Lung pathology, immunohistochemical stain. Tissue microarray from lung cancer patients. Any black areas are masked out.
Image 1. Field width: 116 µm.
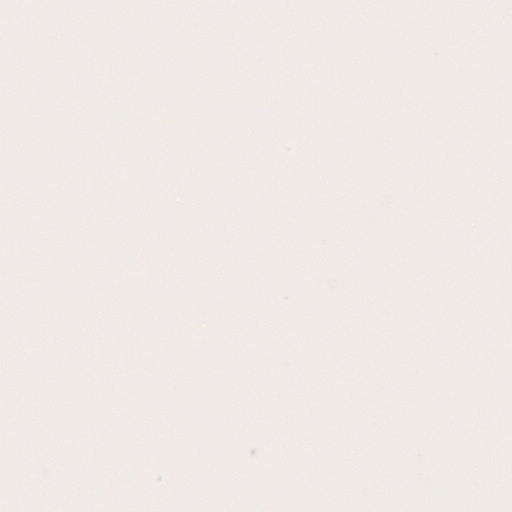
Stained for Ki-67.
Labeled "background".
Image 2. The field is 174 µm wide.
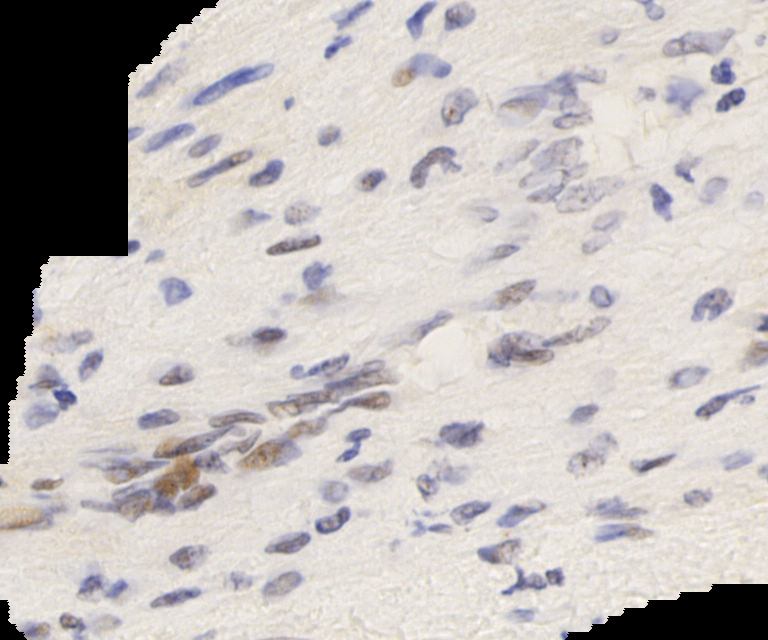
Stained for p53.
This field shows stroma.
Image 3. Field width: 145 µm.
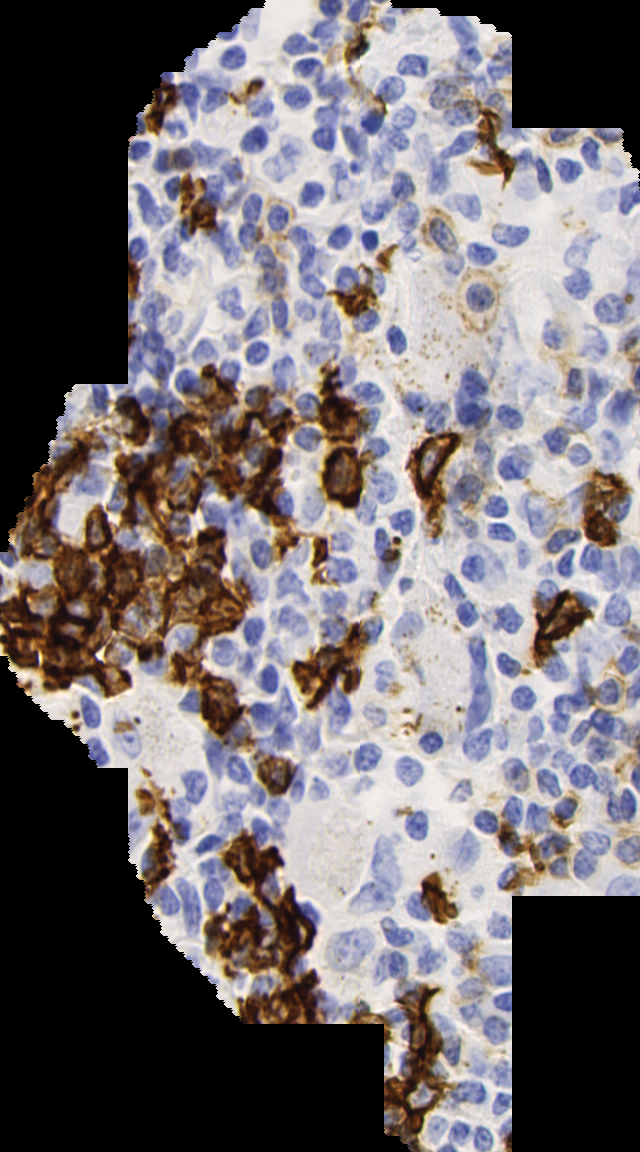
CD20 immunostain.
Tissue type: immune cells.
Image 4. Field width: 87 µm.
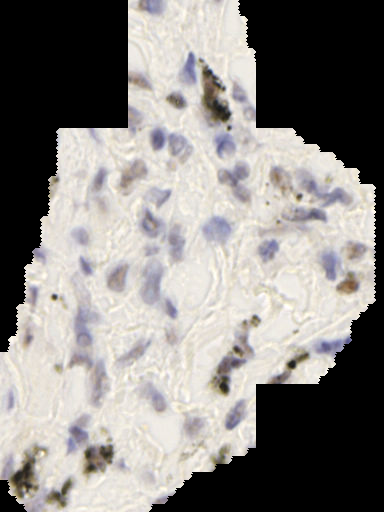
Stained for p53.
This field shows stroma.
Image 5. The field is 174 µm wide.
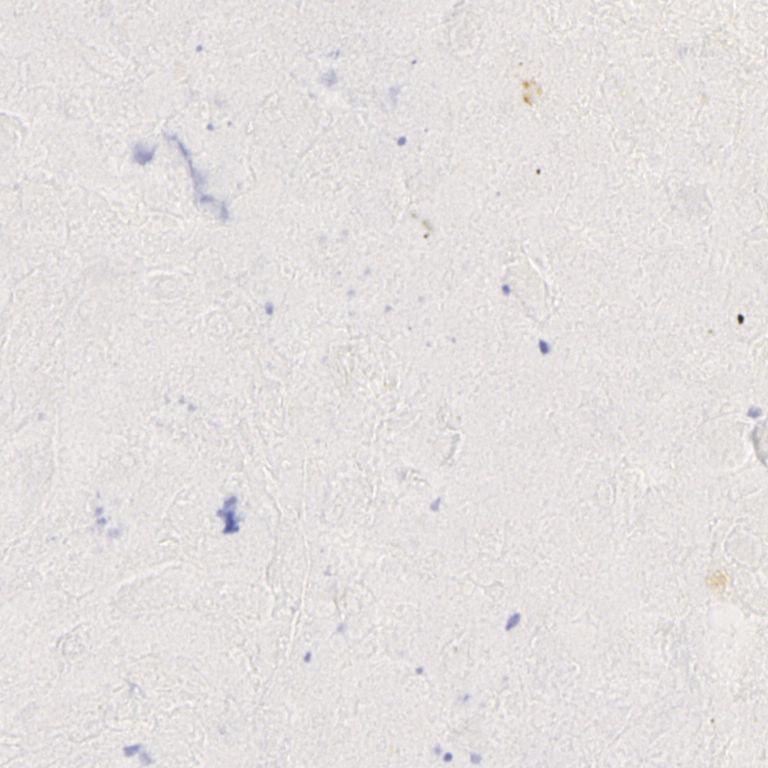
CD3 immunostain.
The region was marked as necrosis.
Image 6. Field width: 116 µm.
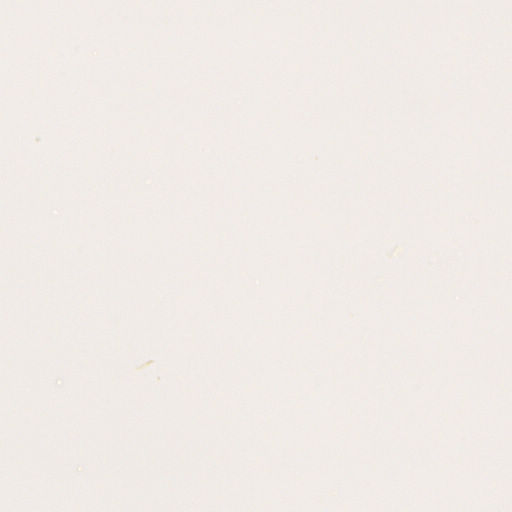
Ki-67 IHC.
Background.